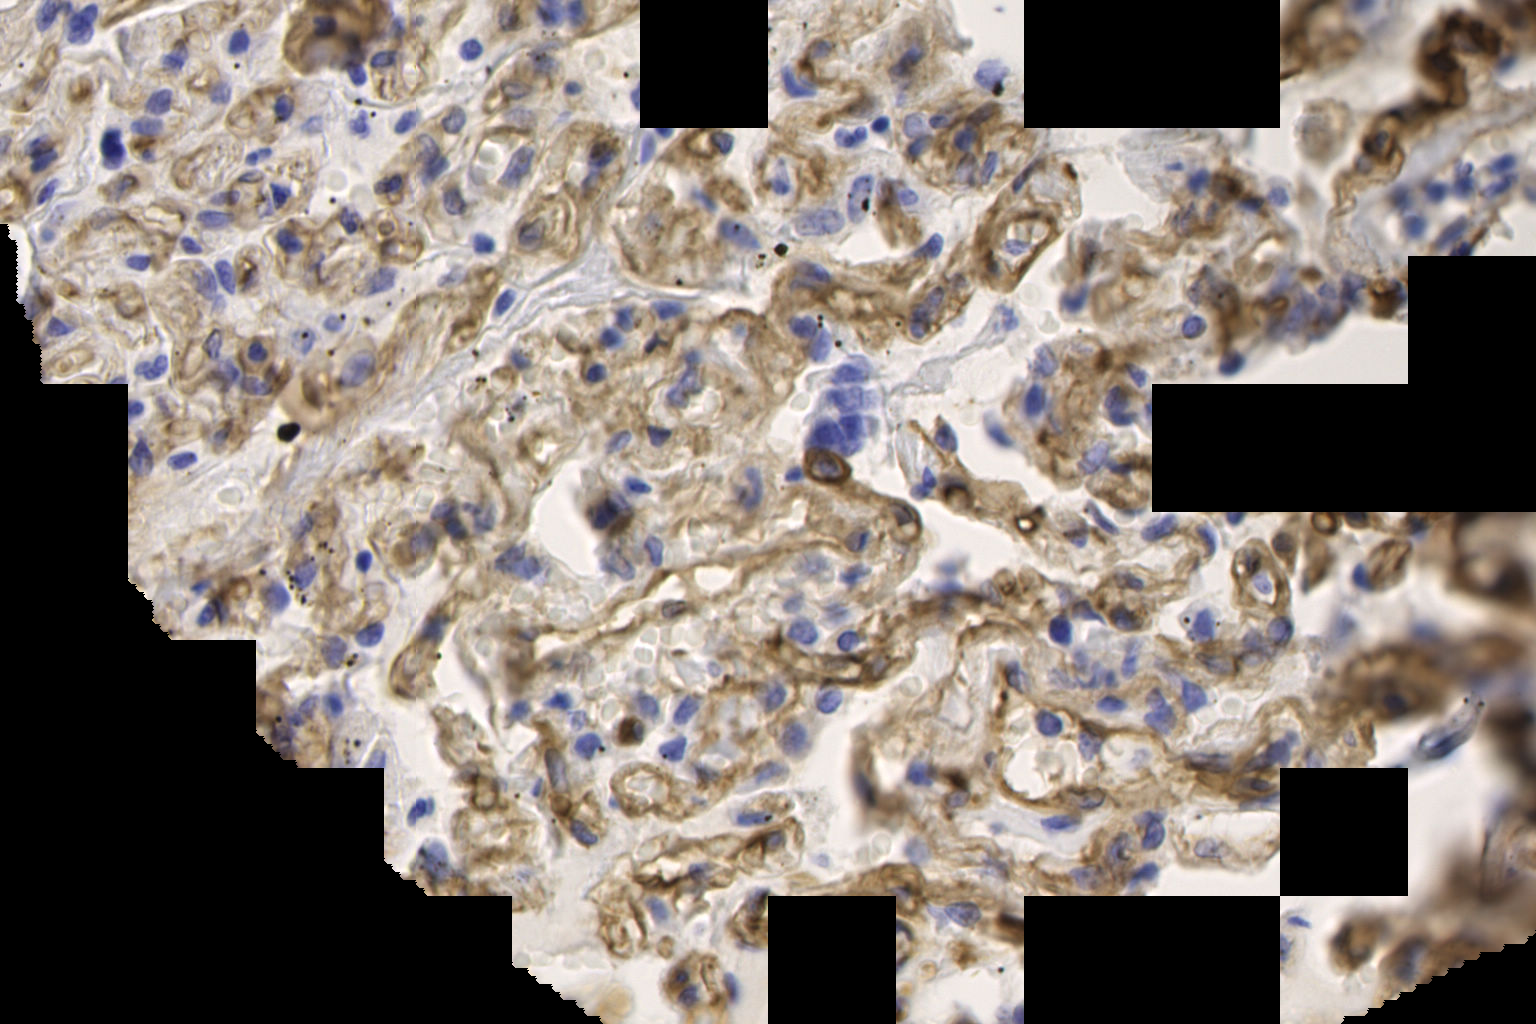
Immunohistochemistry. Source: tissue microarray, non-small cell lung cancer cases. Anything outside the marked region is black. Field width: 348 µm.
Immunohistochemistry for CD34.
{"tissue": "alveoli"}